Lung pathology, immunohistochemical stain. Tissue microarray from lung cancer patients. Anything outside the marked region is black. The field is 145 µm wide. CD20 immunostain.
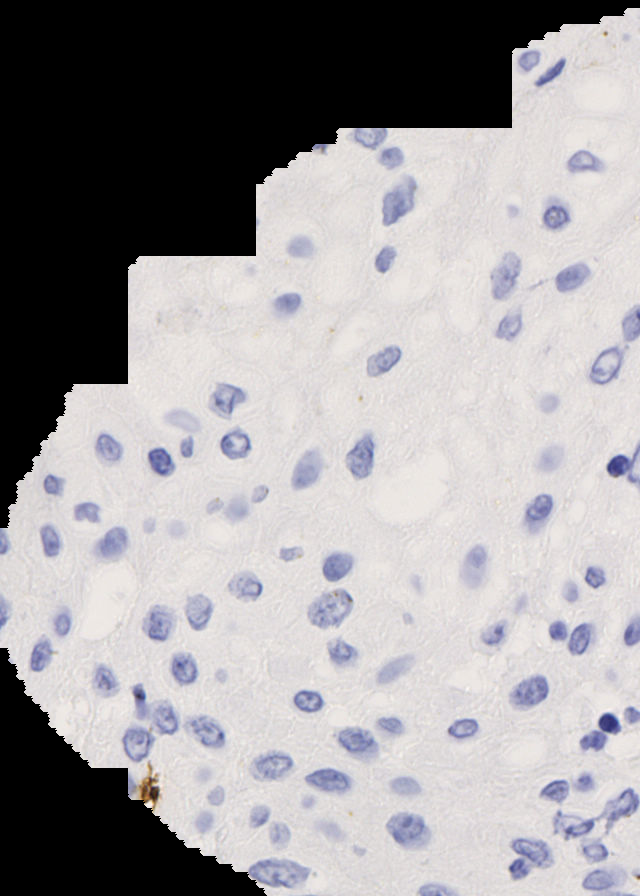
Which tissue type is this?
Tumor.